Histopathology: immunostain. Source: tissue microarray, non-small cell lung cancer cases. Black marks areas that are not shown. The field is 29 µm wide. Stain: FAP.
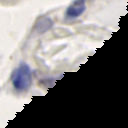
{"tissue": "alveoli"}